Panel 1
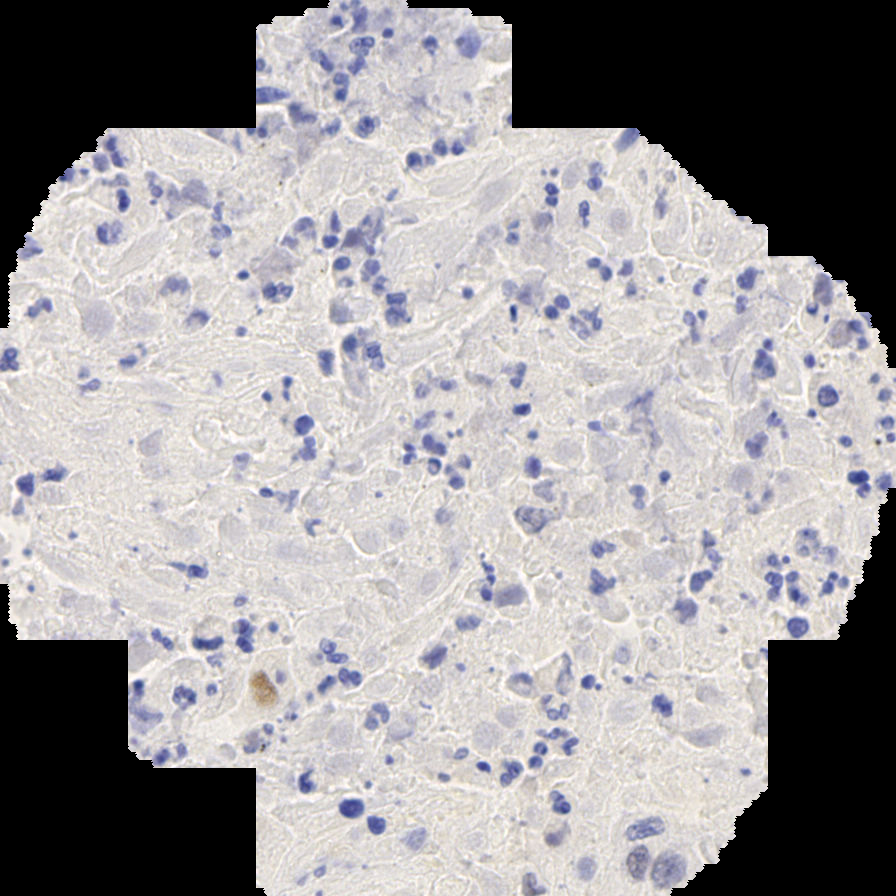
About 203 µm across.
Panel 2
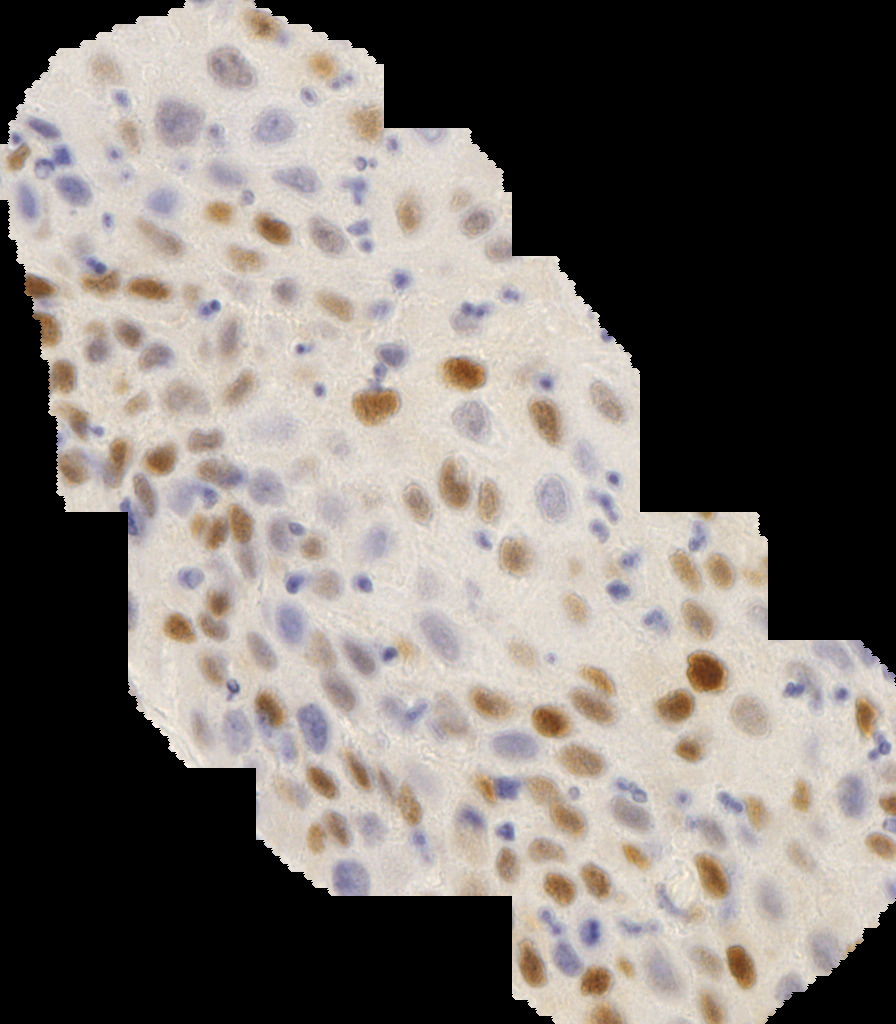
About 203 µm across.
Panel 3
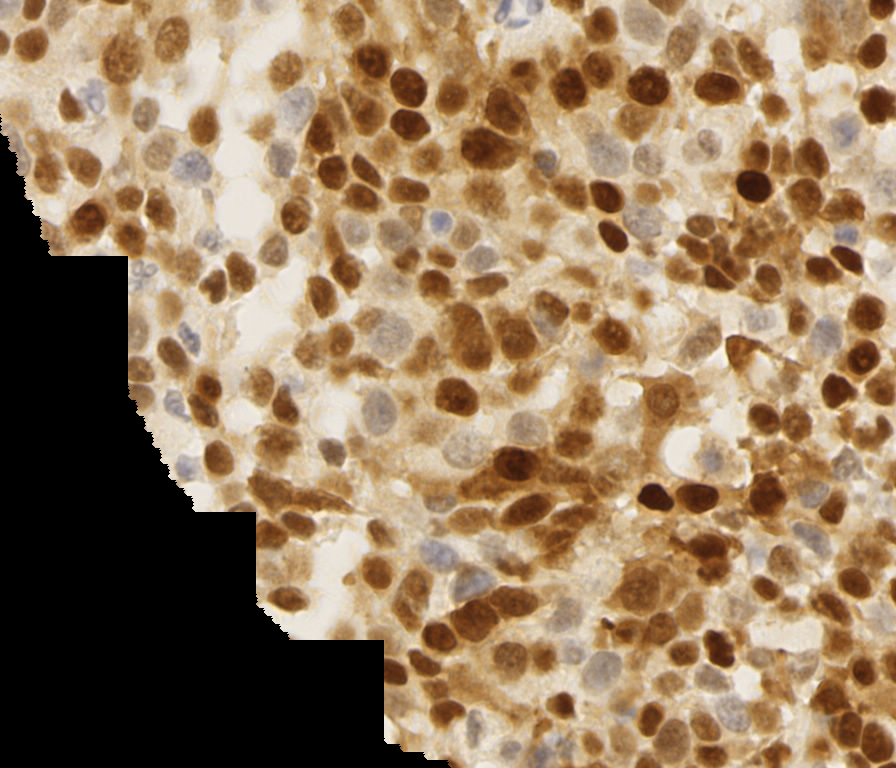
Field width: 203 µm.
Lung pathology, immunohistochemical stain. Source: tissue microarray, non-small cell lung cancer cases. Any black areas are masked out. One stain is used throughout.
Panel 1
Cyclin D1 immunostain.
Tissue type: necrosis.
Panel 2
Tumor.
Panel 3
The field consists mainly of tumor.